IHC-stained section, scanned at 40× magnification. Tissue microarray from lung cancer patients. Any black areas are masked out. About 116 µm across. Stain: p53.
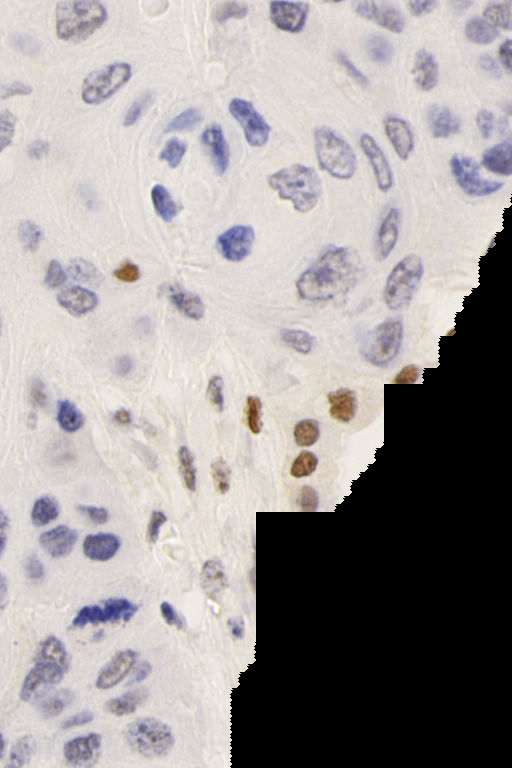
Tissue type: tumor.